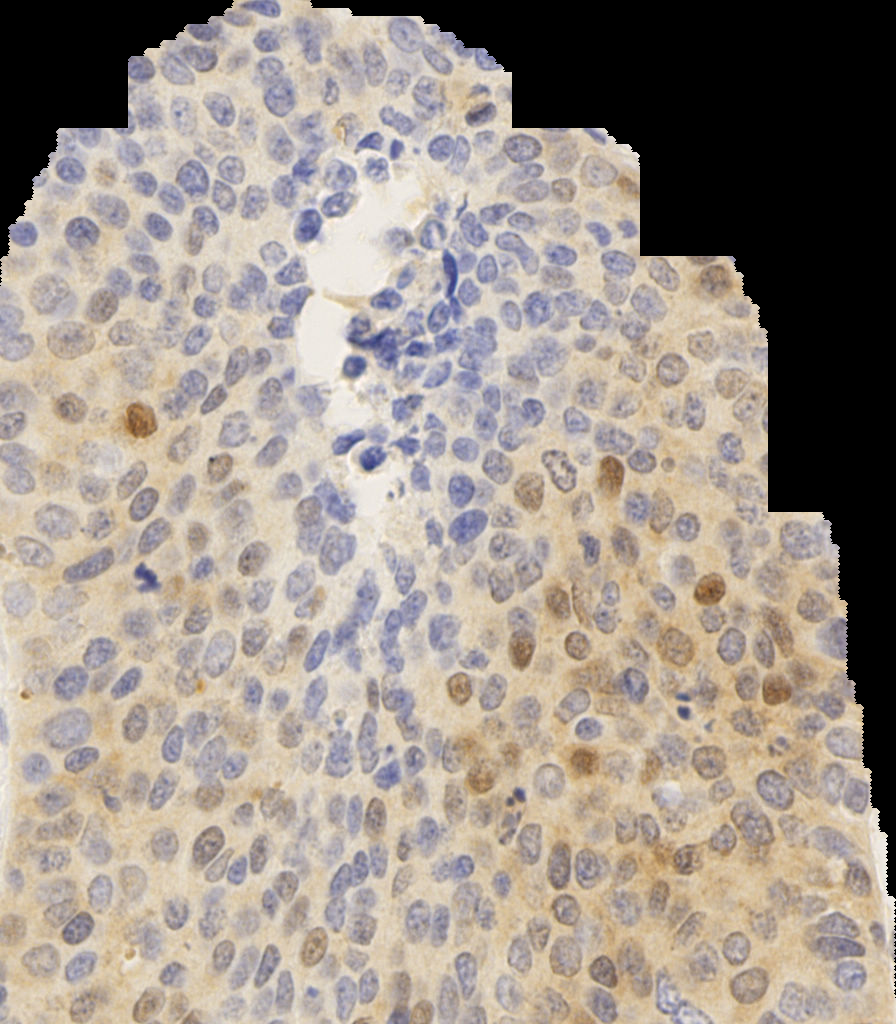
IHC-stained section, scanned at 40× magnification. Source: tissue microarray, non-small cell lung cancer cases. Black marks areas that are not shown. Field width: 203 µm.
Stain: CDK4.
The field consists mainly of tumor tissue.